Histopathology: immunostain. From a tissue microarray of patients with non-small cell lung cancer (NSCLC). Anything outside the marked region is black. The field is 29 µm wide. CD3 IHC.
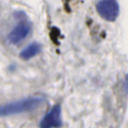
{"tissue": "alveoli"}